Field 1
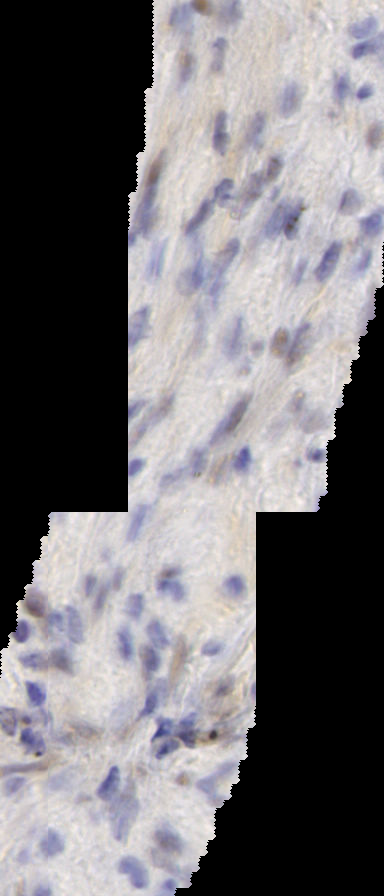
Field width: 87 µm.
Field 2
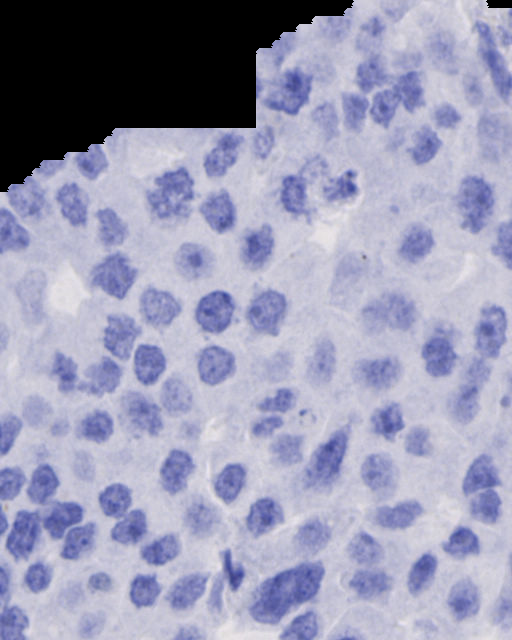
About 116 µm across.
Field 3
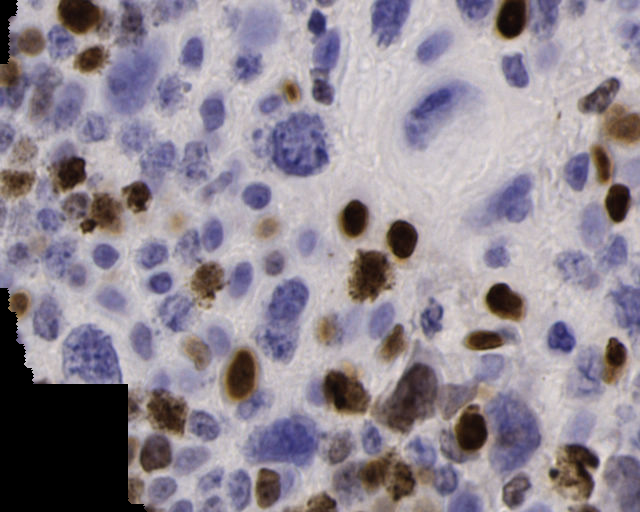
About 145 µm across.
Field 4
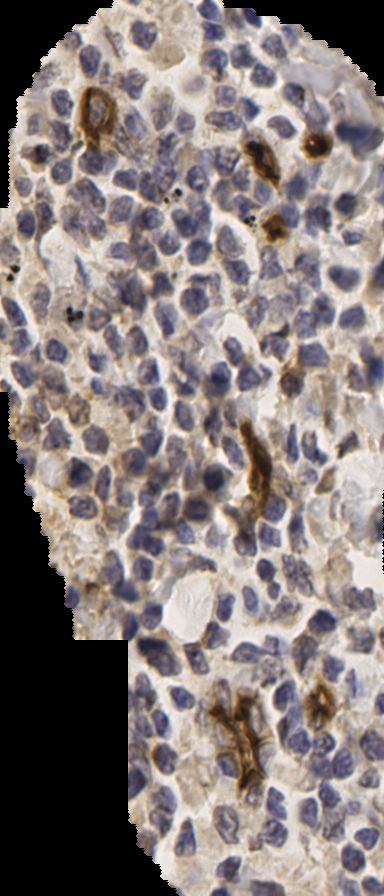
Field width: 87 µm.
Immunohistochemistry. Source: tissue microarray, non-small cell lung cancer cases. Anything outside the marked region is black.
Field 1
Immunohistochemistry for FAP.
Stromal tissue.
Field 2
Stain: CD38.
This field shows tumor cells.
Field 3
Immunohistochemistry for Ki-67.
Tissue type: tumor cells.
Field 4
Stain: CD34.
Immune cells.